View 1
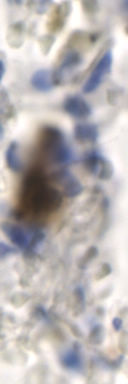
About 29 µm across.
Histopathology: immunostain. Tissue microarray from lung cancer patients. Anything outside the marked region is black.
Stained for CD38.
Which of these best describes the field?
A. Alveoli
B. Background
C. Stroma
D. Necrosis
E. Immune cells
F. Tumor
A. Alveoli
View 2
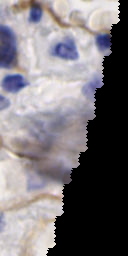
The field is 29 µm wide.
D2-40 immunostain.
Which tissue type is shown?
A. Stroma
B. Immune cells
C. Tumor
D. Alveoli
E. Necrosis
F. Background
D. Alveoli